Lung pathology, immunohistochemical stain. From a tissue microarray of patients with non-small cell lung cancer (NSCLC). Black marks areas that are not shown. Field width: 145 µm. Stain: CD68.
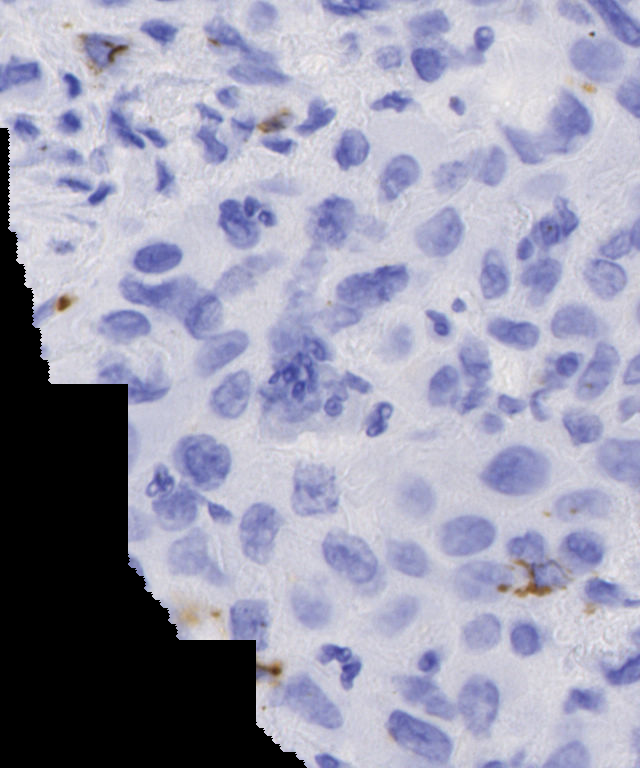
{"tissue": "tumor"}